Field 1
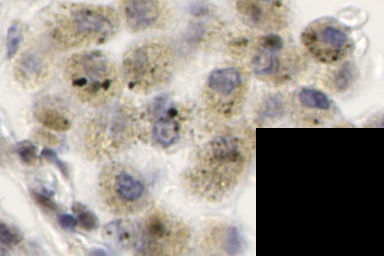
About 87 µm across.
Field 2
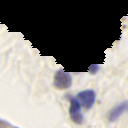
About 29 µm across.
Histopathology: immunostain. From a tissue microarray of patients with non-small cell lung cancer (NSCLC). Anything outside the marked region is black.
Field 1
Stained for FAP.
The field consists mainly of alveolar tissue.
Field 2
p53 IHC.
Alveolar tissue.